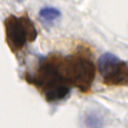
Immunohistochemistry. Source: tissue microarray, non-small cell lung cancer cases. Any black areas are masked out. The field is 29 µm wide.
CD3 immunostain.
Tissue type: alveolar tissue.